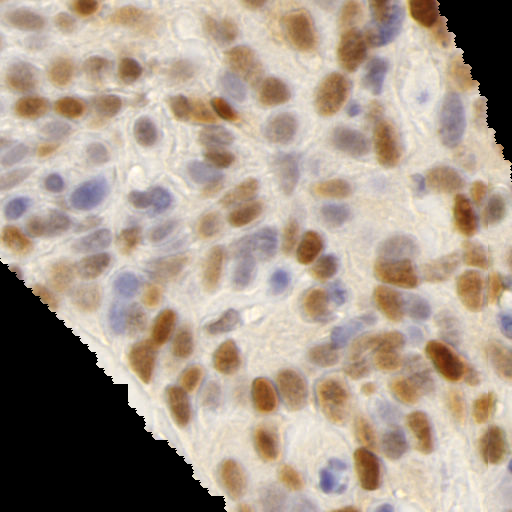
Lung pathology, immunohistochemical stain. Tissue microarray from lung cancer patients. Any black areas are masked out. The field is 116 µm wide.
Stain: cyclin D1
Tissue: tumor